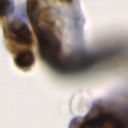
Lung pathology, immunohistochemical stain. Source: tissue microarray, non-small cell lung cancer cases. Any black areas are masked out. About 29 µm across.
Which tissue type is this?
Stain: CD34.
Alveoli.